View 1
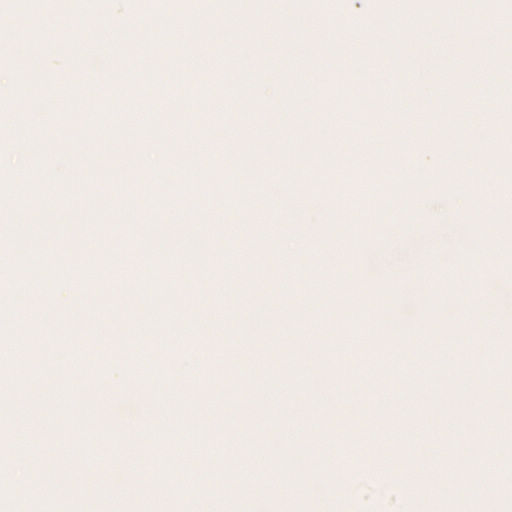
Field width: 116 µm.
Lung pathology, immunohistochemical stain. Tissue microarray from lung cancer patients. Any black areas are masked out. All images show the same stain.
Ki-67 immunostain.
Labeled "background".
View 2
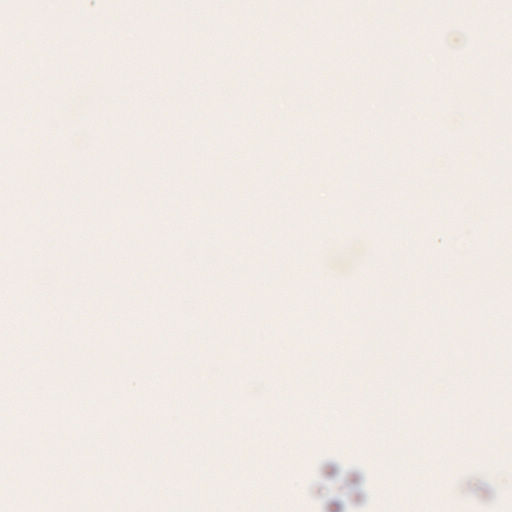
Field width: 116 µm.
Tissue type: background.